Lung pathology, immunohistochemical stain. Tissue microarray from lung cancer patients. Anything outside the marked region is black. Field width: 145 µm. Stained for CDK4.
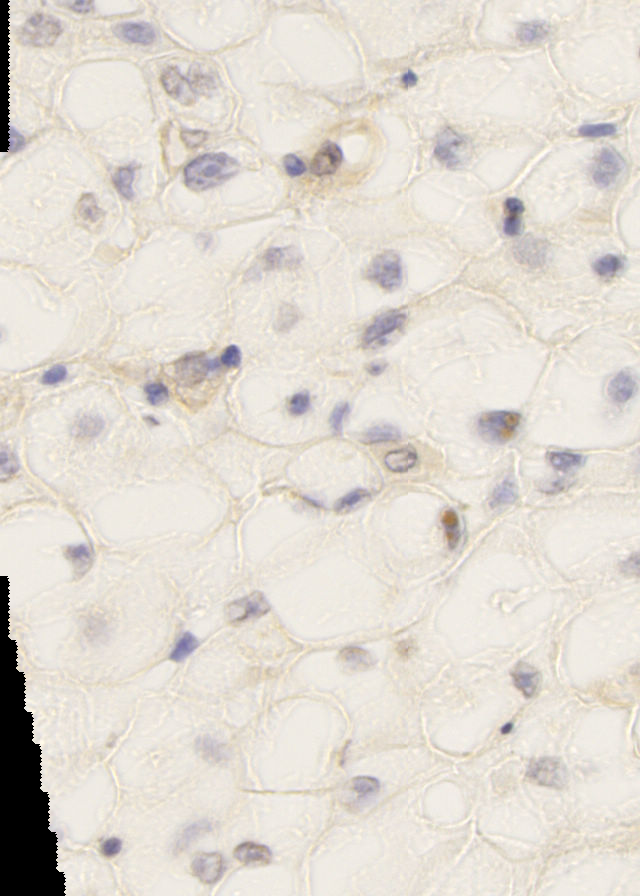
Tissue: tumor